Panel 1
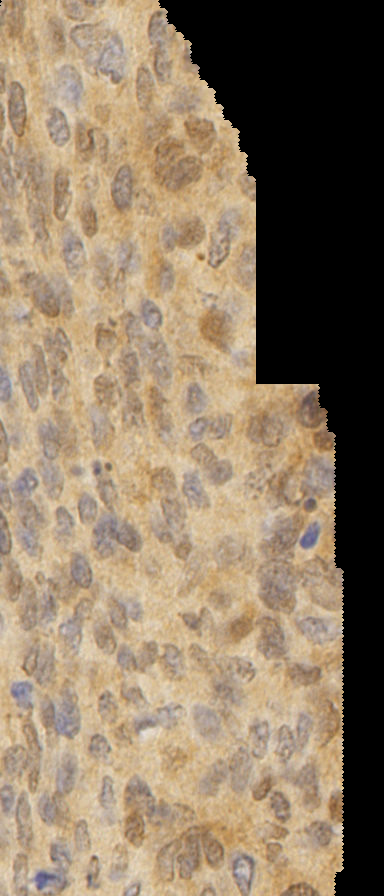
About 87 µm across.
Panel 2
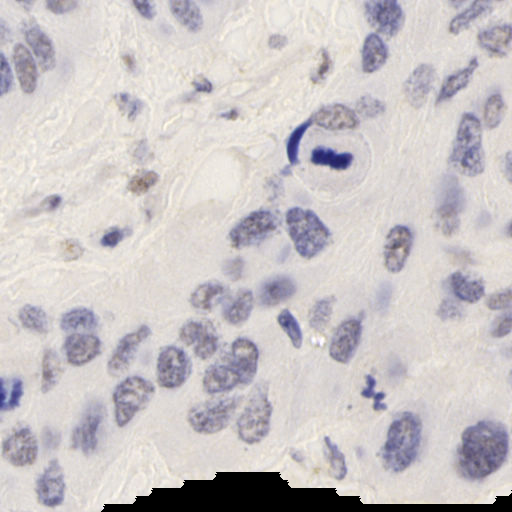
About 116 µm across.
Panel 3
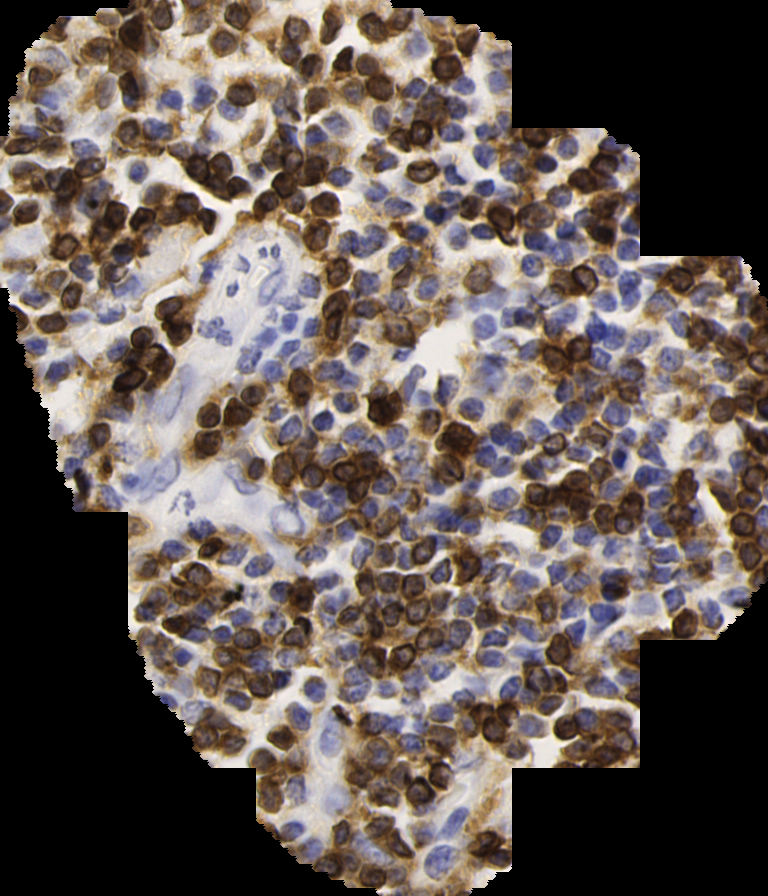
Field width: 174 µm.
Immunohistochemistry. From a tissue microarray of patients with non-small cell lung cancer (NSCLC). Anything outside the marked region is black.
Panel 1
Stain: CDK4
Tissue: tumor
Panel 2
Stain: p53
Tissue: tumor
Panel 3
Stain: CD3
Tissue: immune cells